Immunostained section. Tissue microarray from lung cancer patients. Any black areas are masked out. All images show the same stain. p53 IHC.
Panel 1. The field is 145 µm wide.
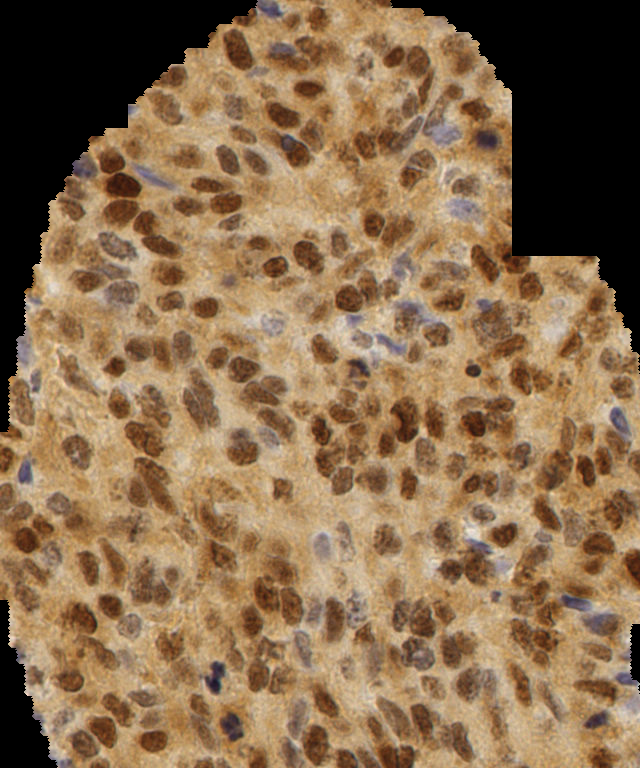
Tissue type: tumor.
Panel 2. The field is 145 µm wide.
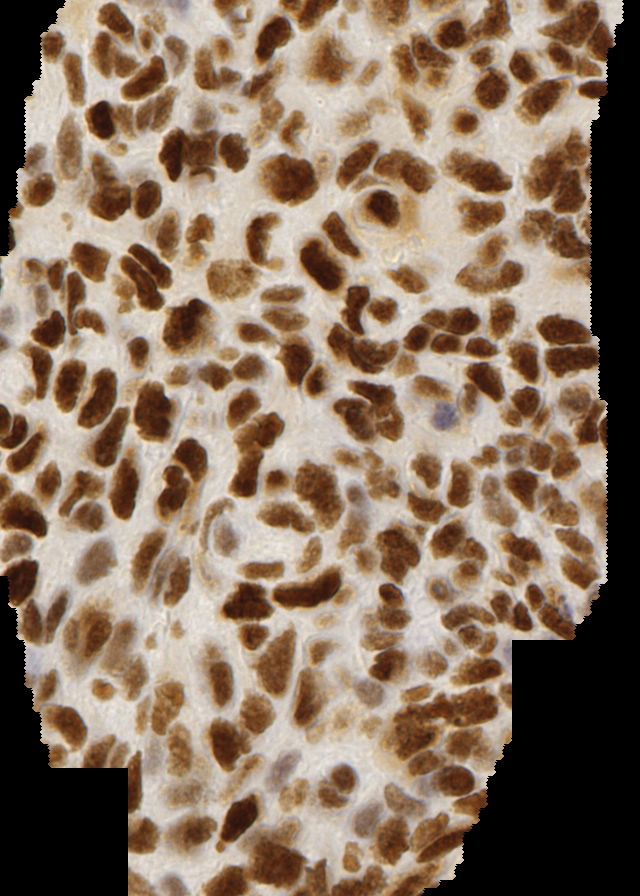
This field shows tumor.